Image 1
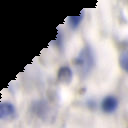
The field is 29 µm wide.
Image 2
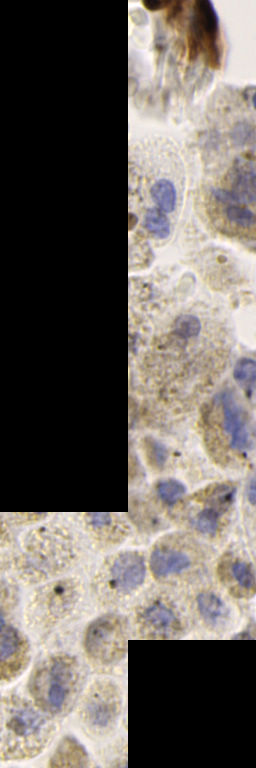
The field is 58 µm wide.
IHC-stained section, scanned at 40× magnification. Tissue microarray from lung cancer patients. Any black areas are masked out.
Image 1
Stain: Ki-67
Tissue: alveoli
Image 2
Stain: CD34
Tissue: alveoli